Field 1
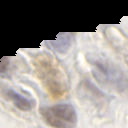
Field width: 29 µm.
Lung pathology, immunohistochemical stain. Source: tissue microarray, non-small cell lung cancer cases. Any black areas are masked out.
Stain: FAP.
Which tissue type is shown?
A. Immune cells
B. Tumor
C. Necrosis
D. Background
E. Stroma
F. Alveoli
F. Alveoli
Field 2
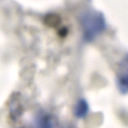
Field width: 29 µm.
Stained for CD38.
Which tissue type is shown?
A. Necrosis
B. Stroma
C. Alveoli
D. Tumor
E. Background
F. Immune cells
C. Alveoli